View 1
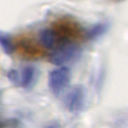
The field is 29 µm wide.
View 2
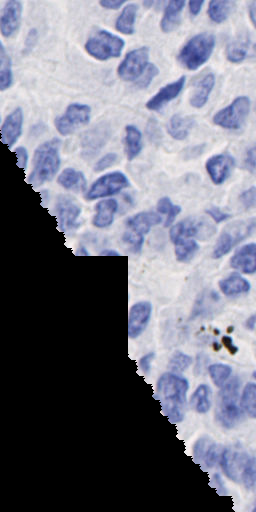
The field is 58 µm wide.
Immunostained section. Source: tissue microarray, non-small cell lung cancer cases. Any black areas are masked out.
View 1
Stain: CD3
Tissue: alveoli
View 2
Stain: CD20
Tissue: tumor